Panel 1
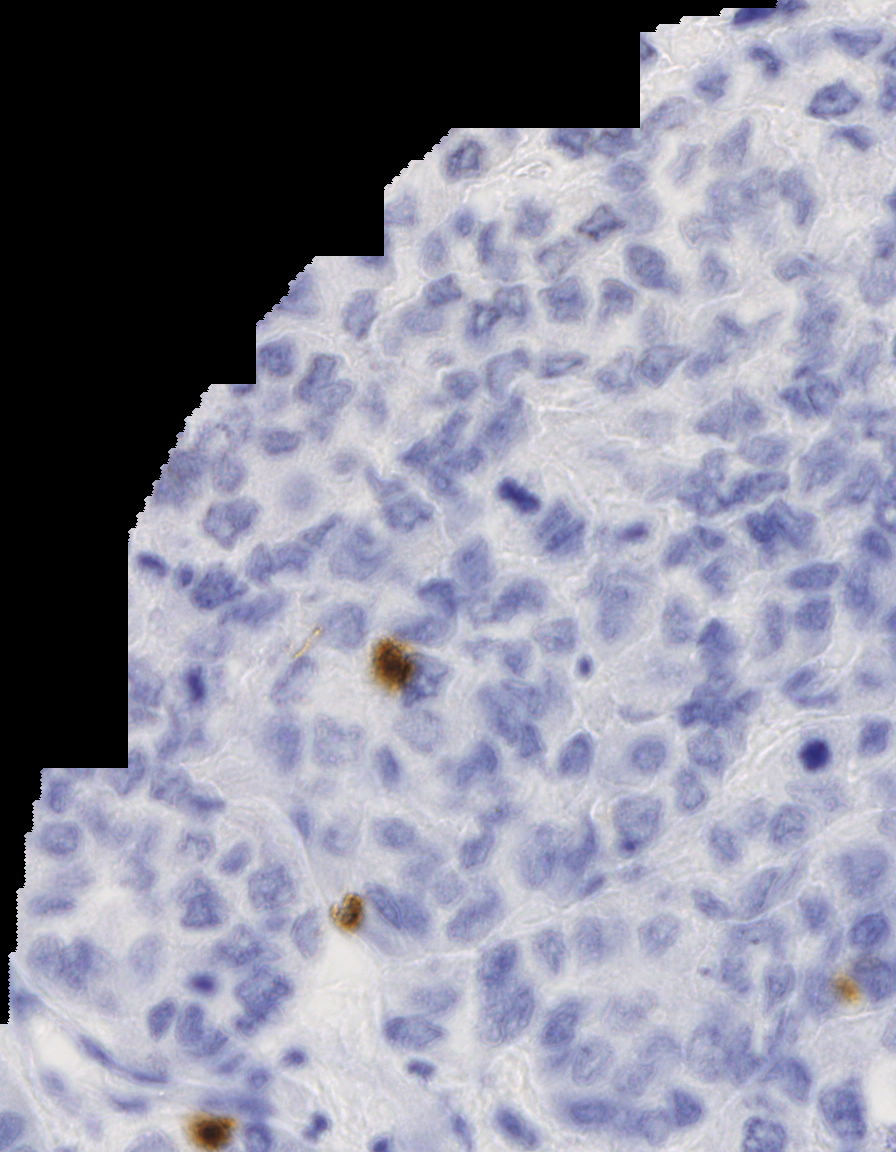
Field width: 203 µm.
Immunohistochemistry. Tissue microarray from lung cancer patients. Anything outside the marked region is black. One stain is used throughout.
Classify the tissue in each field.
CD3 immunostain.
Tumor tissue.
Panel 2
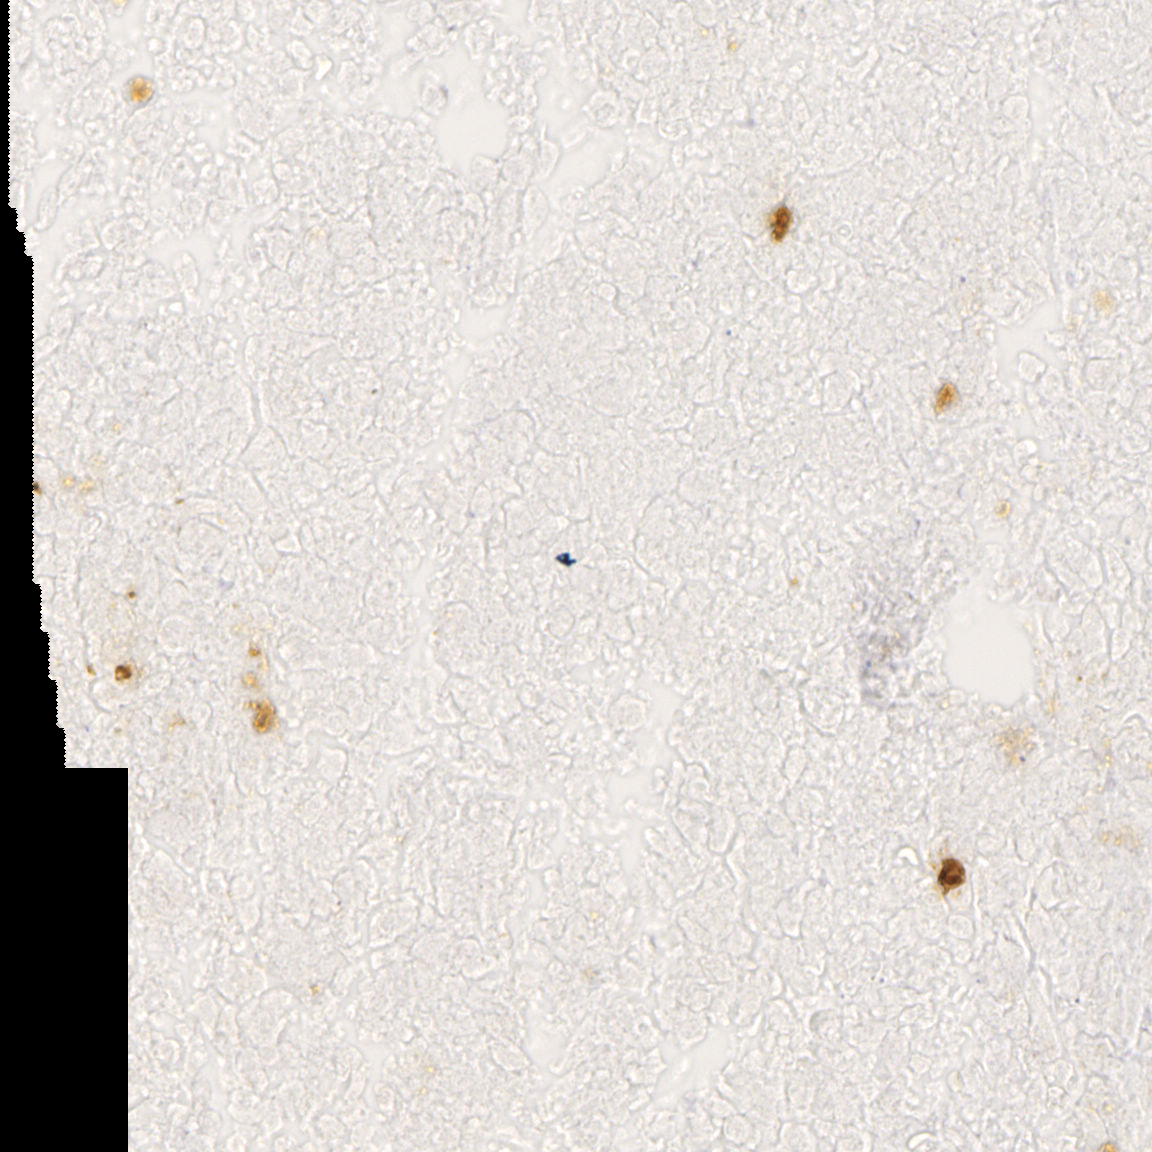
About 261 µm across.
Necrotic tissue.